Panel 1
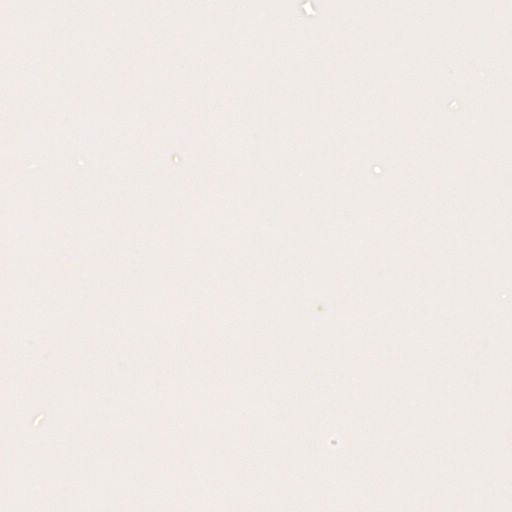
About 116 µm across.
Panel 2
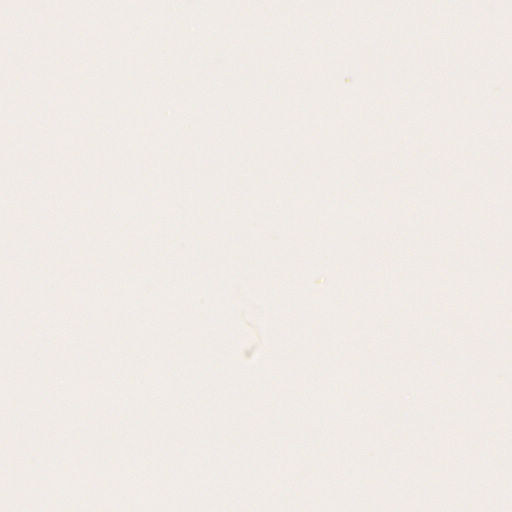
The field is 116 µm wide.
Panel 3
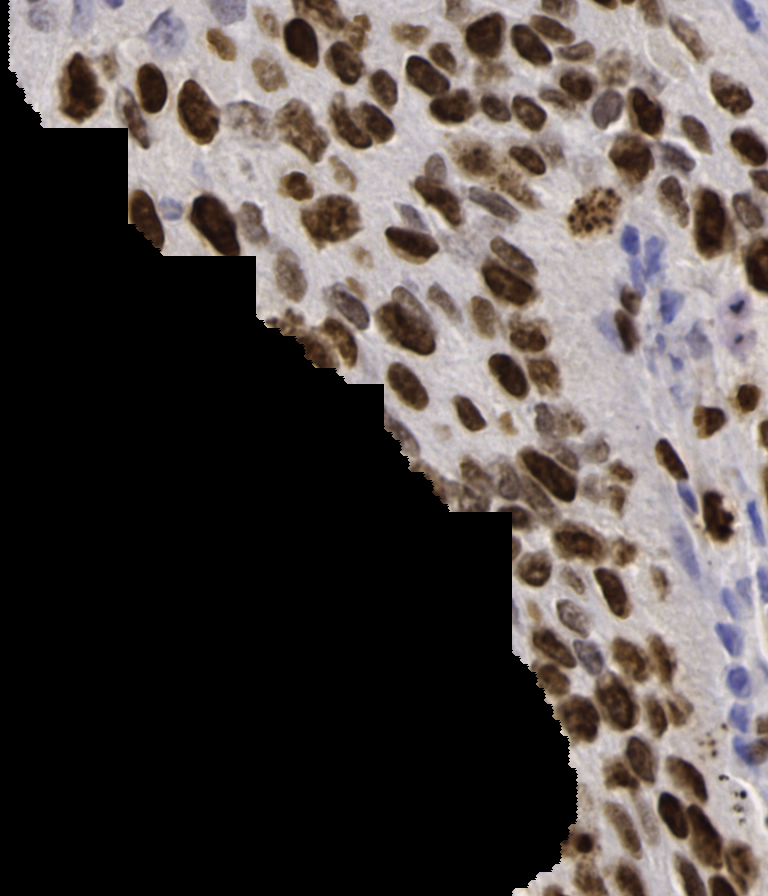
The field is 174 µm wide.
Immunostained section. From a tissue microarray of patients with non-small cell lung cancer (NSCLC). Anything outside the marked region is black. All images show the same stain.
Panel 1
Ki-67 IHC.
Background.
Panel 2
Background.
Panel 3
Tissue type: tumor tissue.